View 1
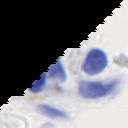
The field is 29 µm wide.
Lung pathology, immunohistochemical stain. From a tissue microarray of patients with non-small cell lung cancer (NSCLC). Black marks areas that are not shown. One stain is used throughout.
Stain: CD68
Tissue: alveoli
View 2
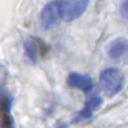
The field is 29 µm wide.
Tissue: alveoli